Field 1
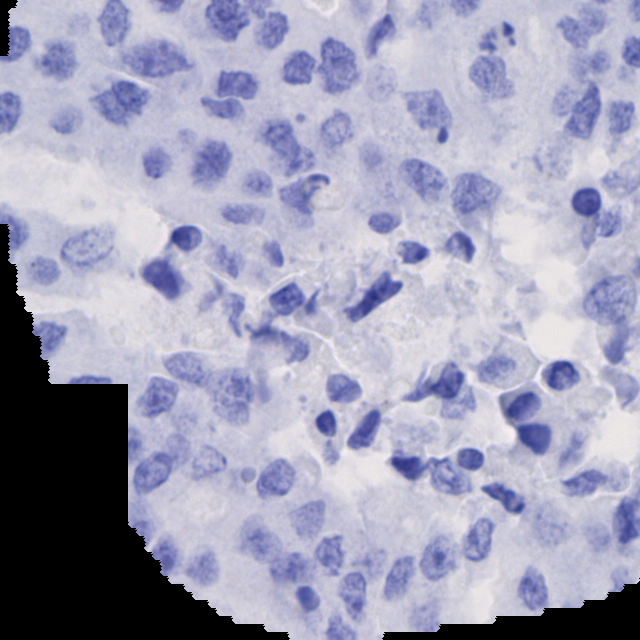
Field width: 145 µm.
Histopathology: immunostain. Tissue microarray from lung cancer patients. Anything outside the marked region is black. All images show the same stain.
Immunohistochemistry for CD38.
Tumor tissue.
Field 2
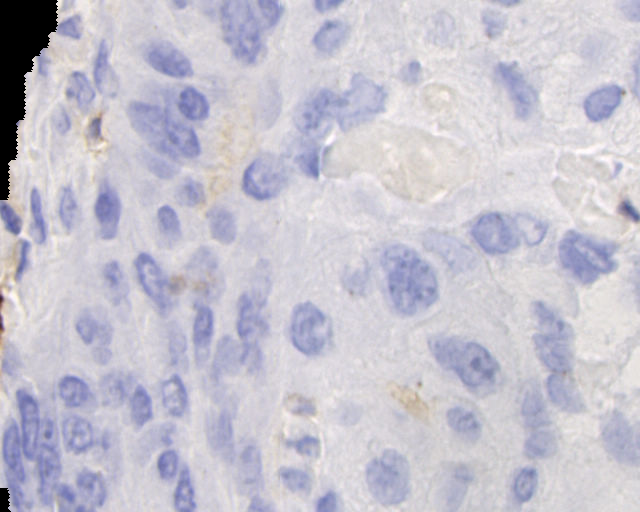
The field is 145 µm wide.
This field shows tumor tissue.
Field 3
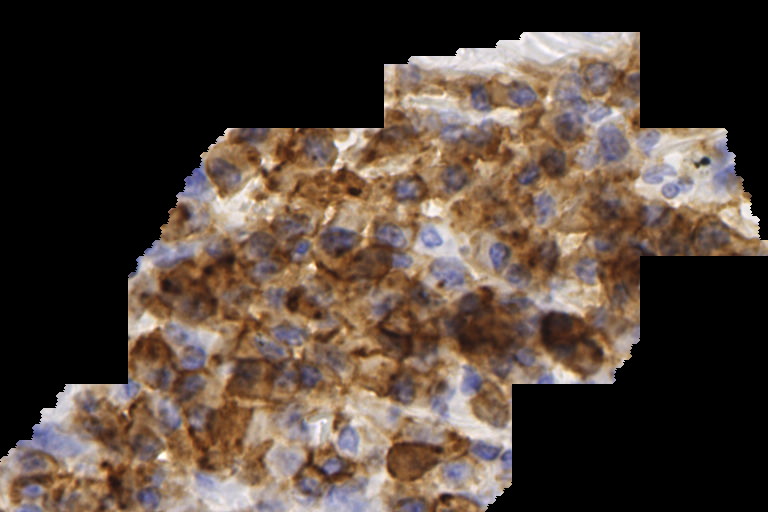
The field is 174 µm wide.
Tissue type: immune cells.